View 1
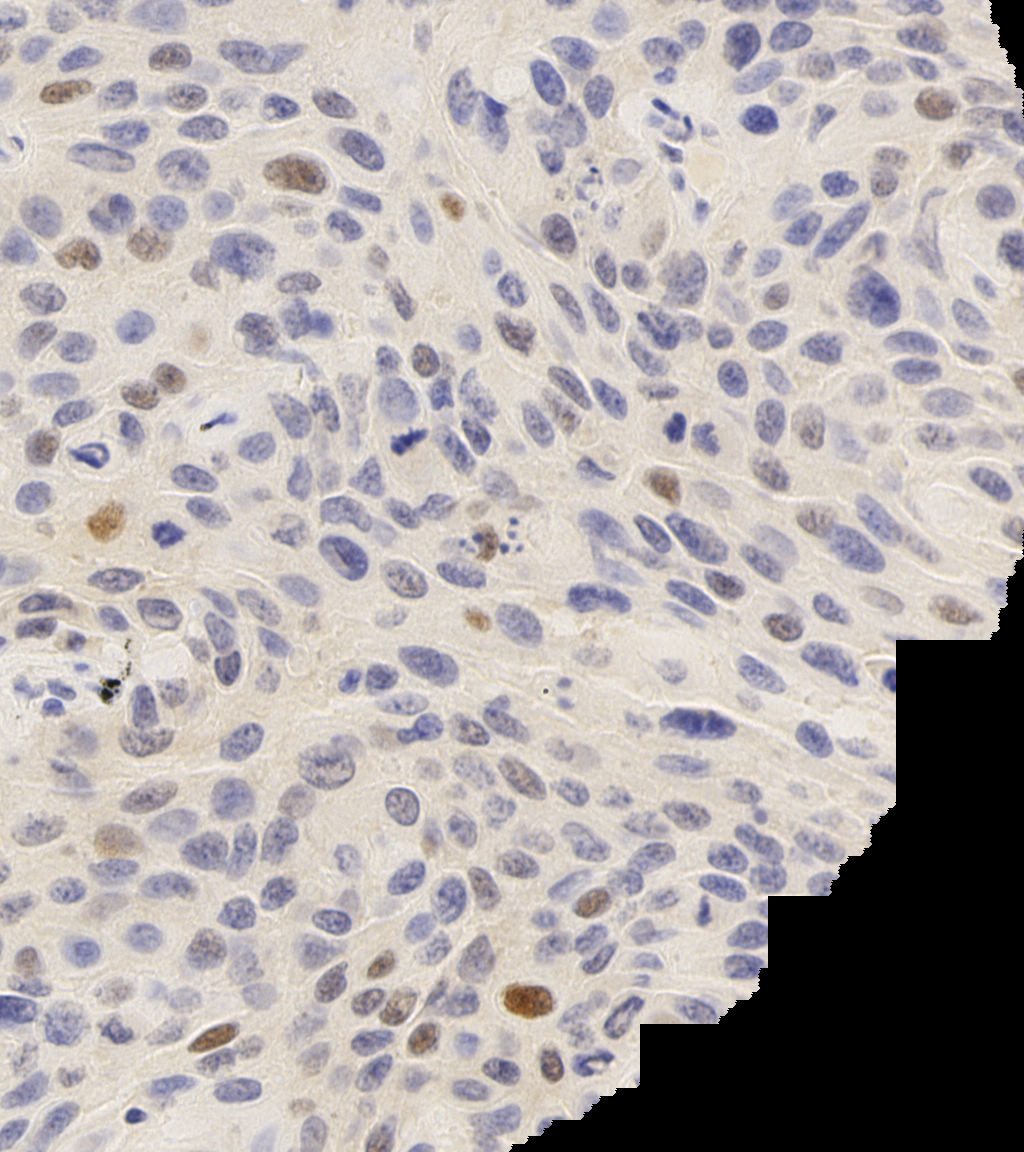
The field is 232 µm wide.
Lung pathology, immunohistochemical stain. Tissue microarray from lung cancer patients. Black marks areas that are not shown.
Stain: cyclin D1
Tissue: tumor
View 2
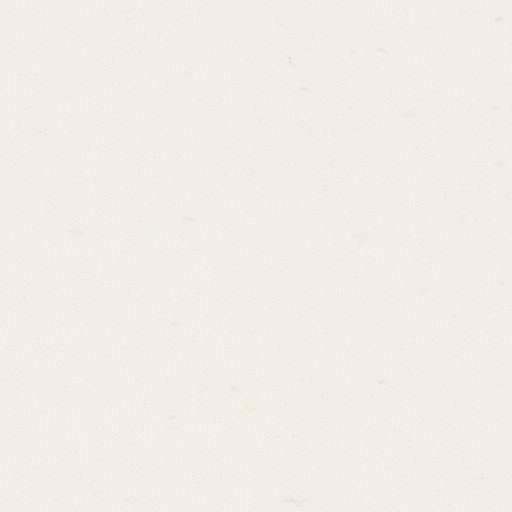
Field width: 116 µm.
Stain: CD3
Tissue: background
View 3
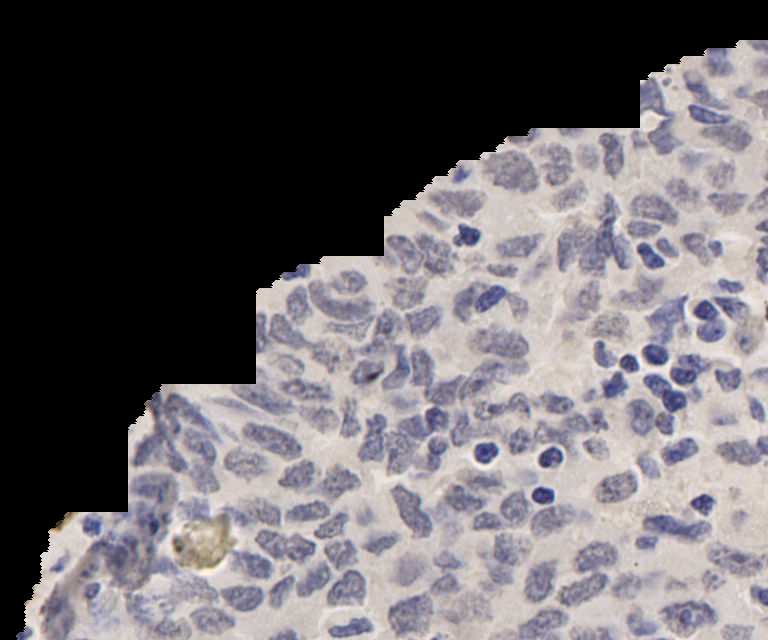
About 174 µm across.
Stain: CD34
Tissue: tumor
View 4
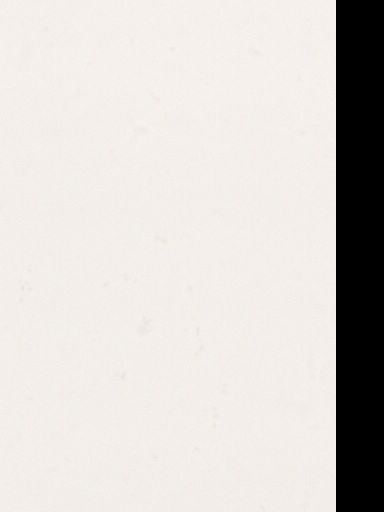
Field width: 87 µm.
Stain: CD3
Tissue: background